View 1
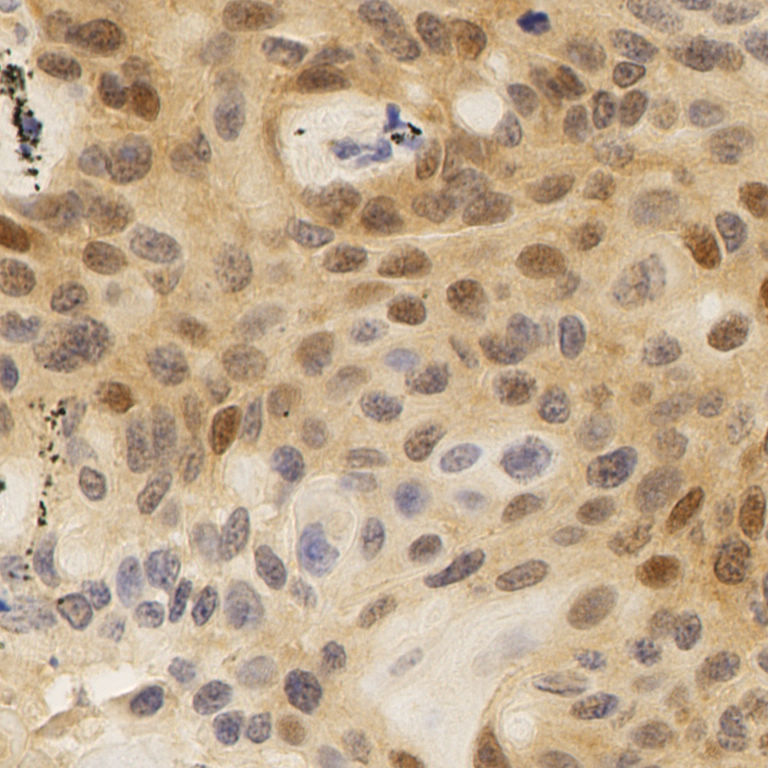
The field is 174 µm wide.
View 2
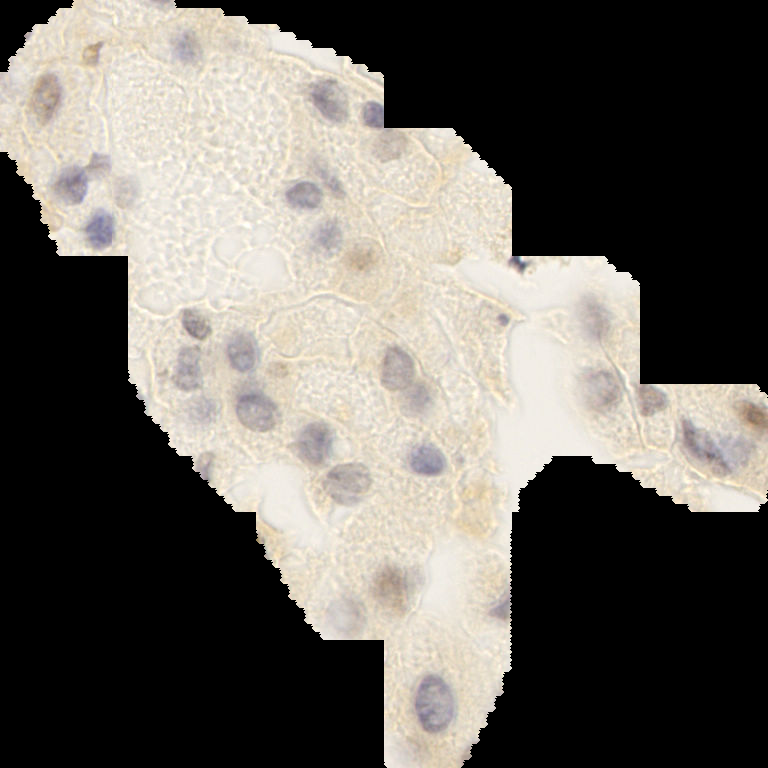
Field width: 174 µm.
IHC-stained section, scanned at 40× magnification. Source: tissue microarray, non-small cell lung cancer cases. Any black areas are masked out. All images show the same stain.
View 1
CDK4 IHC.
The region was marked as tumor tissue.
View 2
The field consists mainly of tumor tissue.